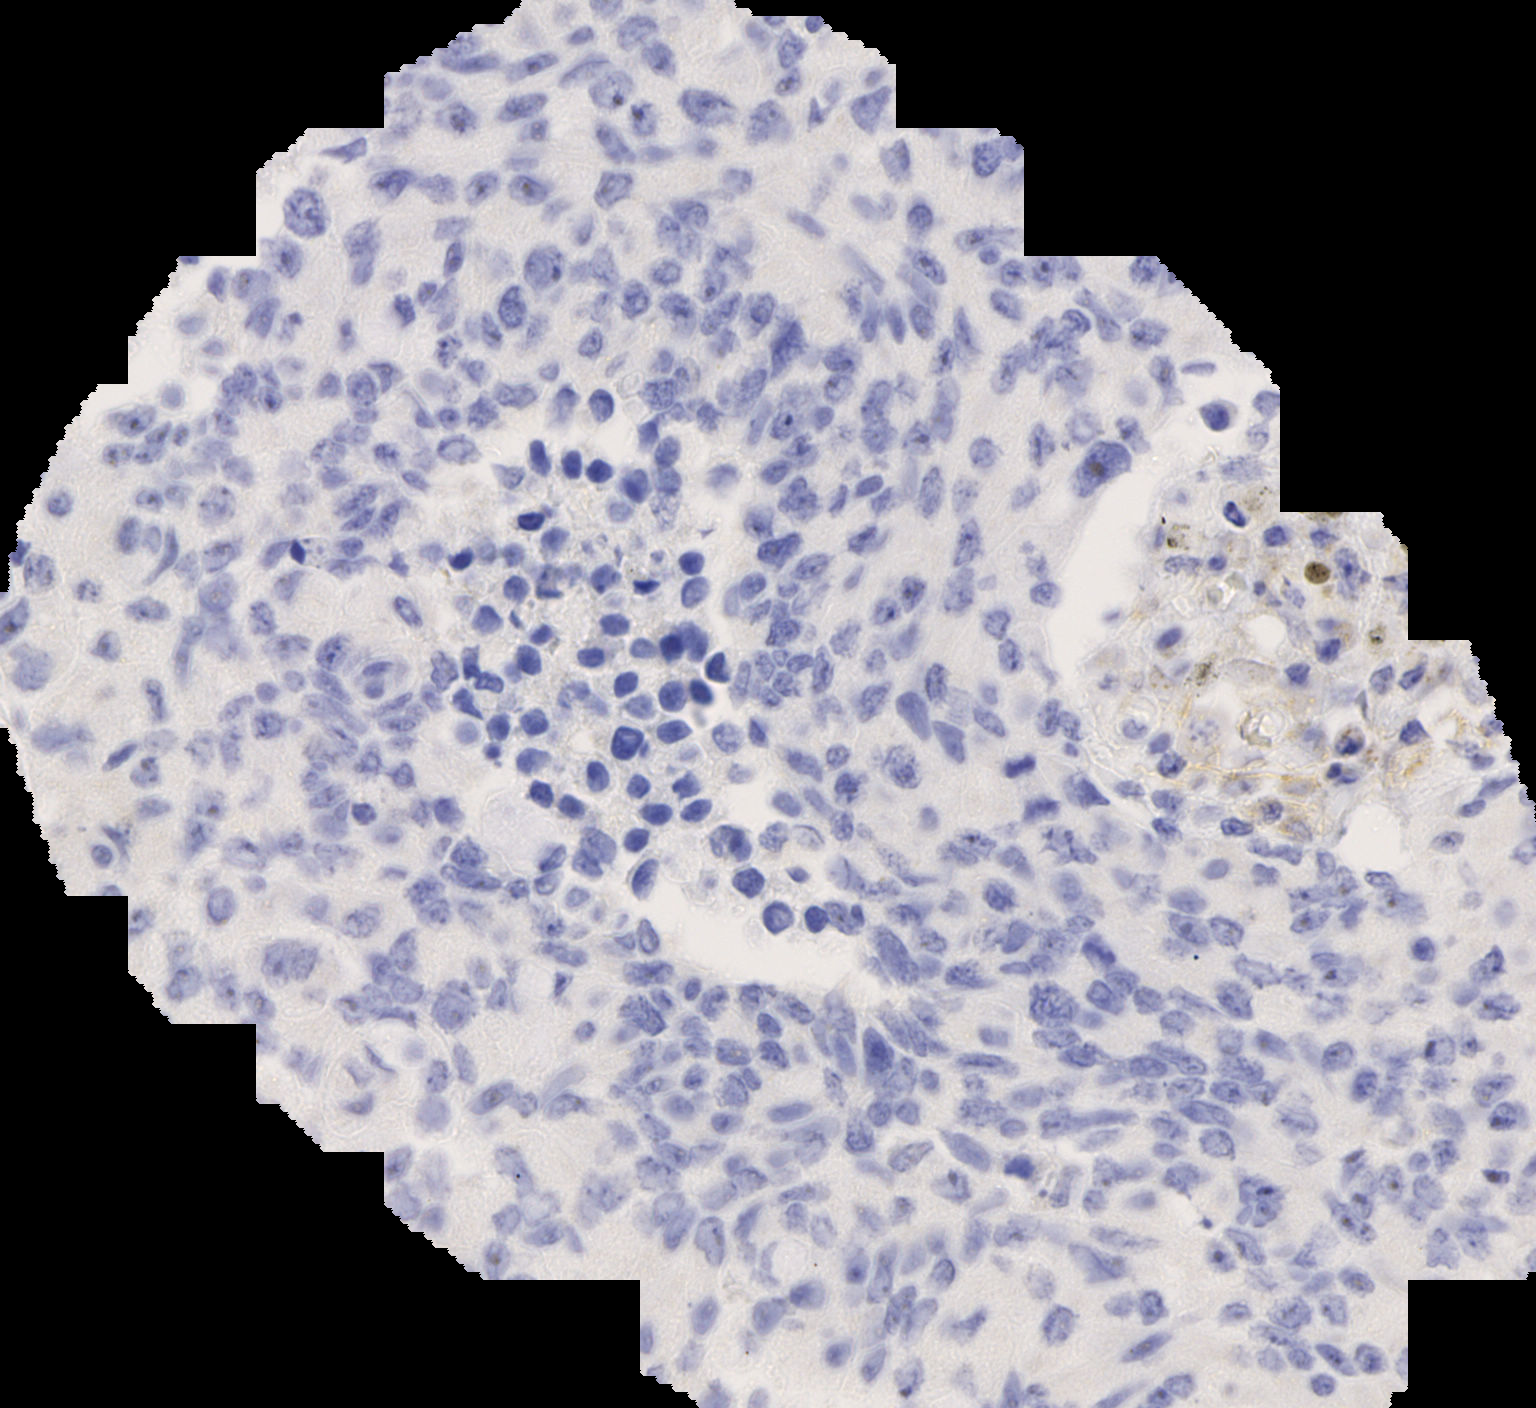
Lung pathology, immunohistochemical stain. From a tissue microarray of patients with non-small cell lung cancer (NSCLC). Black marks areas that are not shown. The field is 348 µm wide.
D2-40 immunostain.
Tumor tissue.